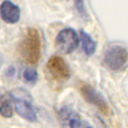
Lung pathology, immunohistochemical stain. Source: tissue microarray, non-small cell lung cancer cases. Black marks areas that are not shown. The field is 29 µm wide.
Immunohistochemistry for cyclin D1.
This field shows alveoli.